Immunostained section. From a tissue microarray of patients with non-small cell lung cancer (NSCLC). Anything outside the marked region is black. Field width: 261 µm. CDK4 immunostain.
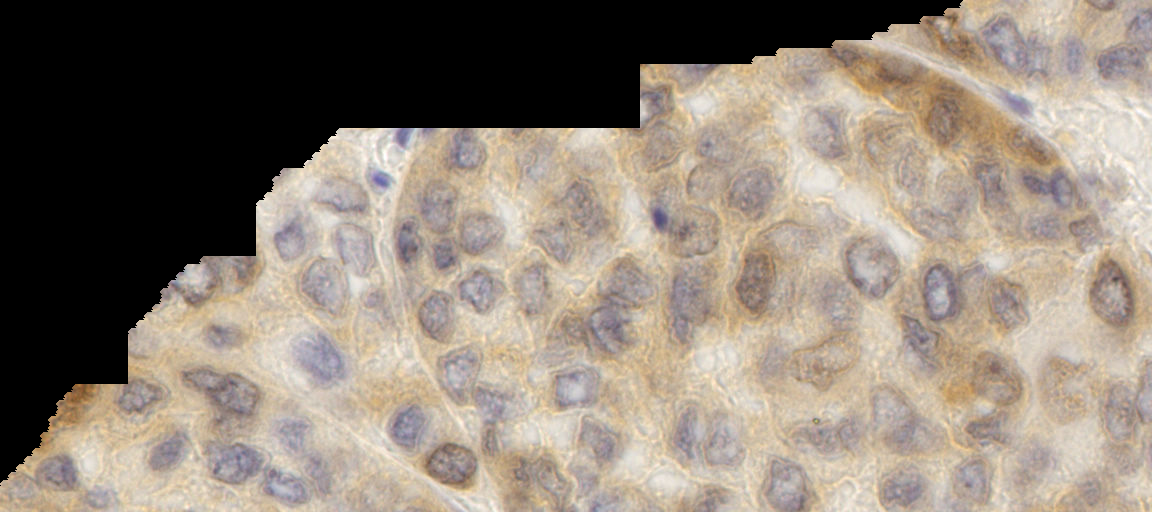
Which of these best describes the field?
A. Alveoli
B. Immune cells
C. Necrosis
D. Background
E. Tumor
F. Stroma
E. Tumor